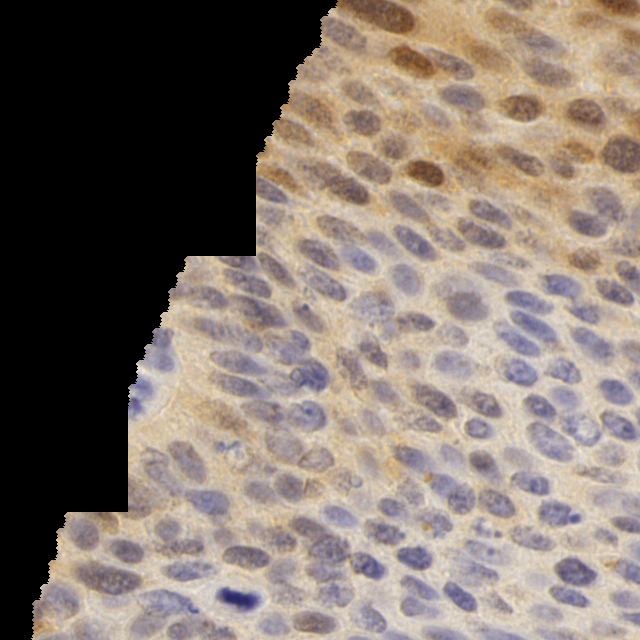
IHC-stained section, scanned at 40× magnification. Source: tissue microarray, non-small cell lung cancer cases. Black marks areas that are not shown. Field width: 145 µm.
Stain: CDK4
Tissue: tumor